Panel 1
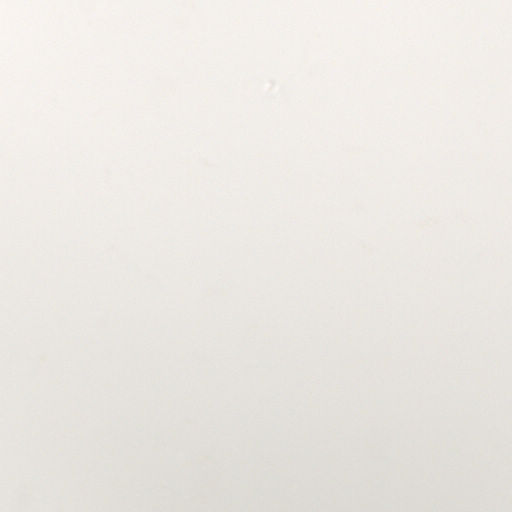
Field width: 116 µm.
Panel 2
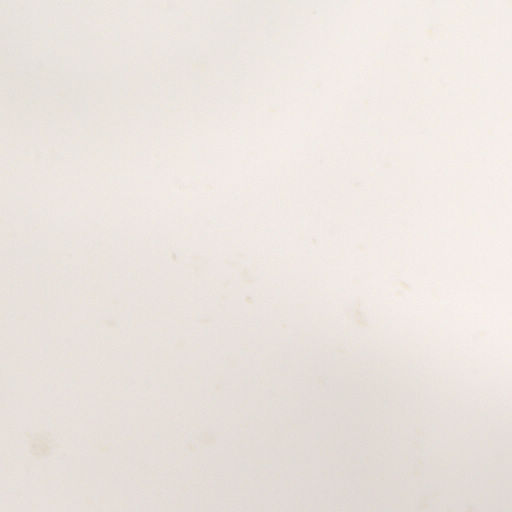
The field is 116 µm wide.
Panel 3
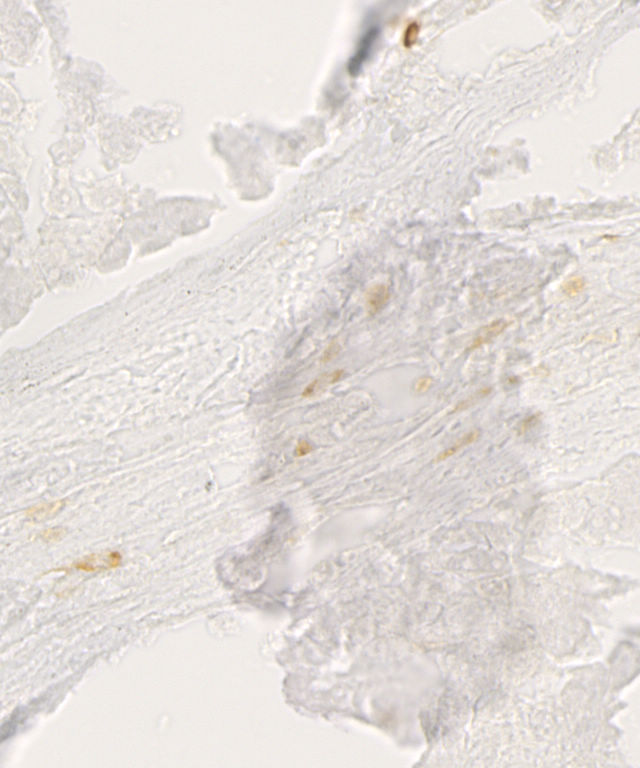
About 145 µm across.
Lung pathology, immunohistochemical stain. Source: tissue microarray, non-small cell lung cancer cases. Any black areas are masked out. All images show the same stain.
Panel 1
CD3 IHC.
Background.
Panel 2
Tissue type: background.
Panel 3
This field shows necrosis.